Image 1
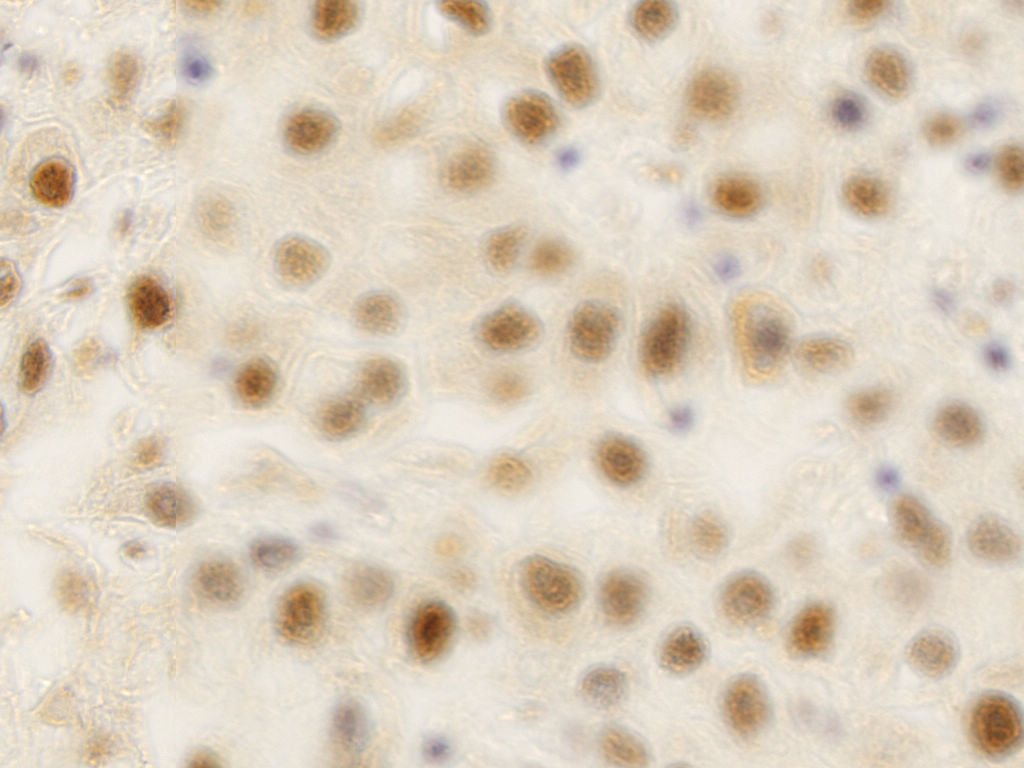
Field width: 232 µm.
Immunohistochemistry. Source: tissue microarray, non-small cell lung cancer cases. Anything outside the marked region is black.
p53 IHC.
Predominantly tumor.
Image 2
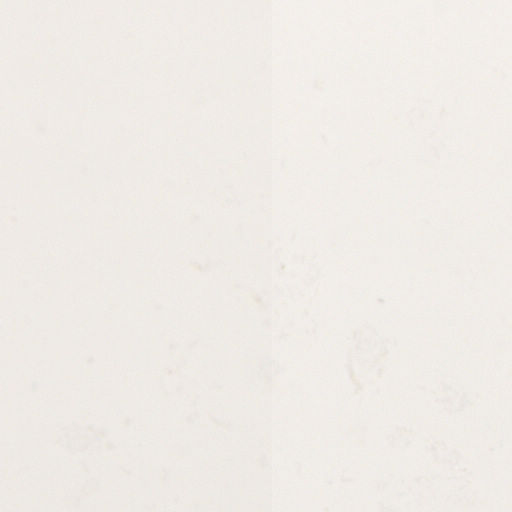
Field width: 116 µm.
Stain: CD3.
Labeled "background".
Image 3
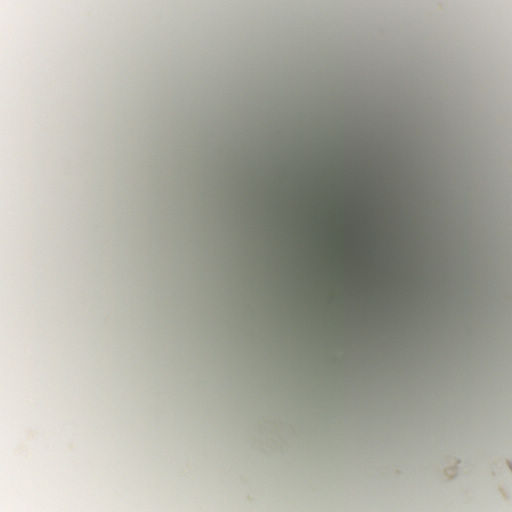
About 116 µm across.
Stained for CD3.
Background.
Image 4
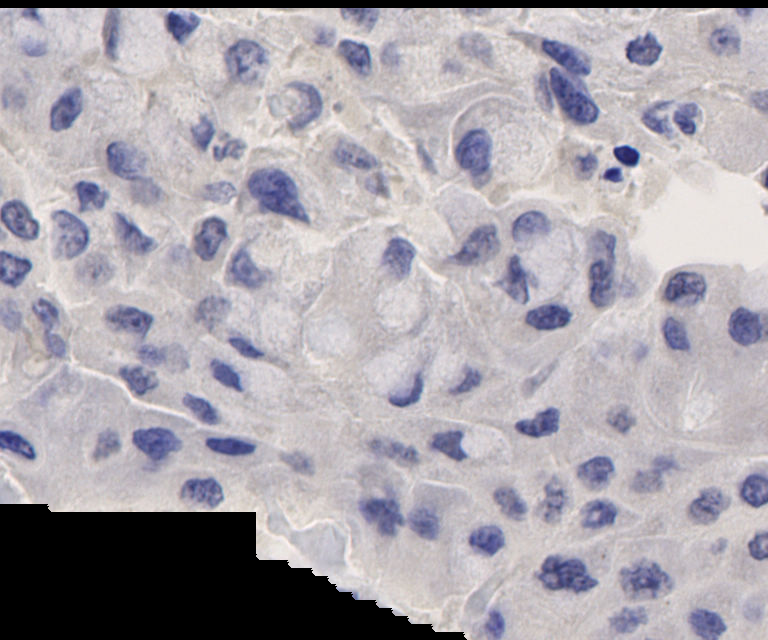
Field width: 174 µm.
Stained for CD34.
The region was marked as tumor.
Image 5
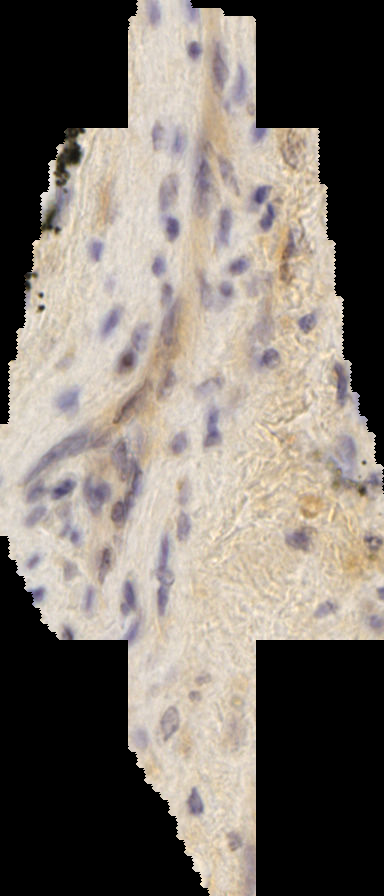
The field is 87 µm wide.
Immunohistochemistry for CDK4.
This field shows stroma.
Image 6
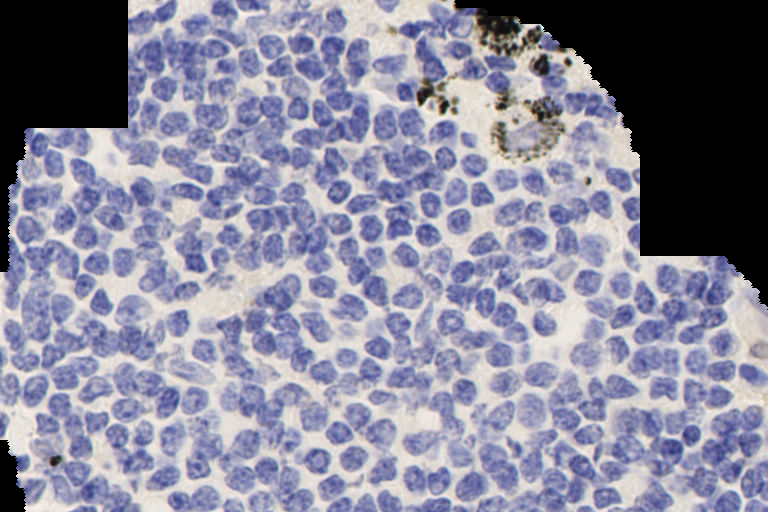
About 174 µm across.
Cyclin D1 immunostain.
This field shows immune cells.